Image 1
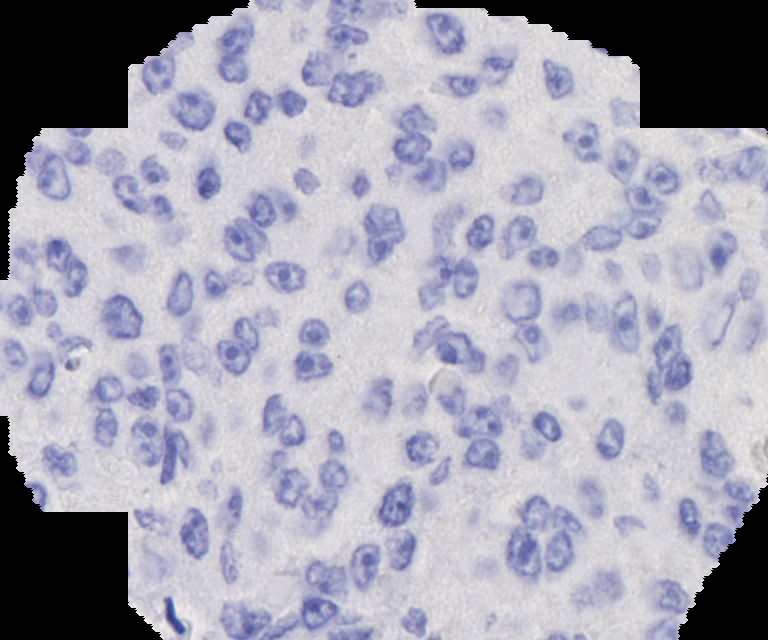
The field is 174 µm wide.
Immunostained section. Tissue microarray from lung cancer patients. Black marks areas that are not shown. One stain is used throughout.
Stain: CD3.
Predominantly tumor.
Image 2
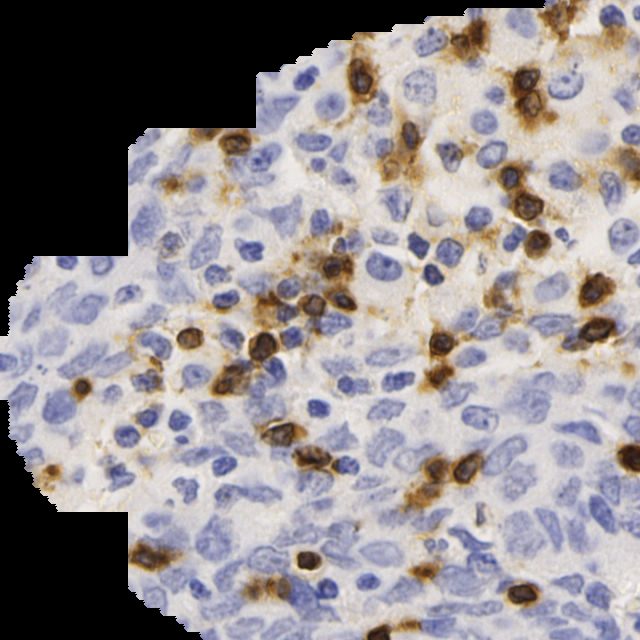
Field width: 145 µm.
The region was marked as tumor.